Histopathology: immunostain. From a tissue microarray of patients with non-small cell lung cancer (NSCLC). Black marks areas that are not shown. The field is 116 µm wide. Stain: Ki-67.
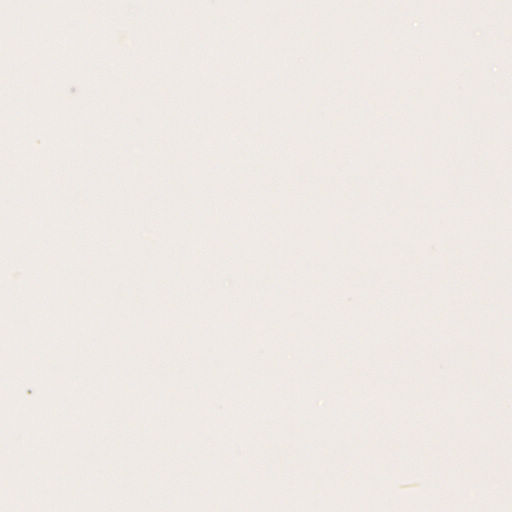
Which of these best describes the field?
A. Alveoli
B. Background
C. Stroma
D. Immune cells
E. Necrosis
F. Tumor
B. Background